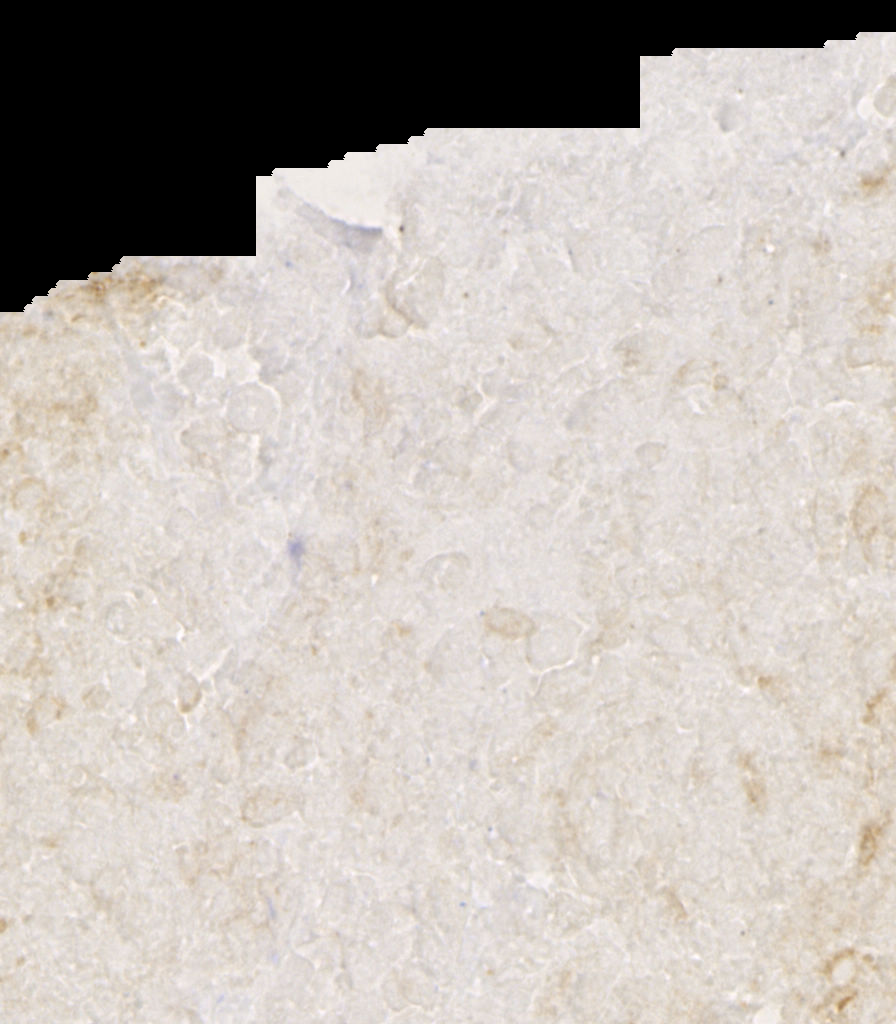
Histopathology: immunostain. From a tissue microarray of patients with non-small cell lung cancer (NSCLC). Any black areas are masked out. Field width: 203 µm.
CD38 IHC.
This field shows necrosis.